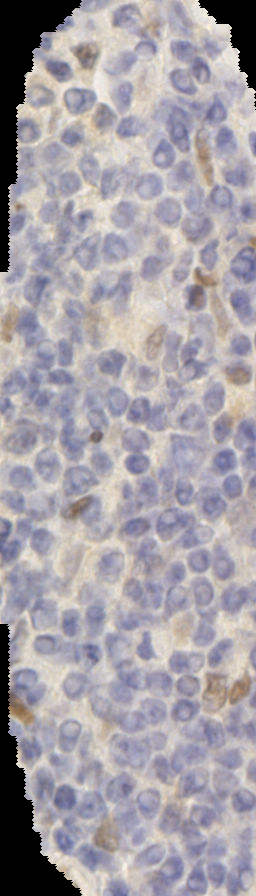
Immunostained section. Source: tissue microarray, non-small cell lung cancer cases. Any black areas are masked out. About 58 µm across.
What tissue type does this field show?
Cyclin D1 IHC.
Immune cells.